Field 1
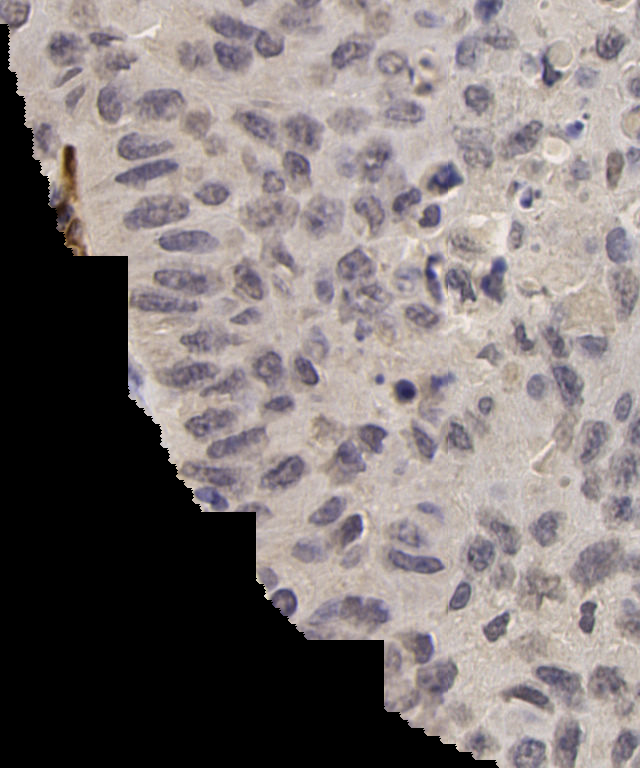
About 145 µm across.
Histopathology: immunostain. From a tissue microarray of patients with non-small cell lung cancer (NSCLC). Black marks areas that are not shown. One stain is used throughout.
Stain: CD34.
{"tissue": "tumor"}
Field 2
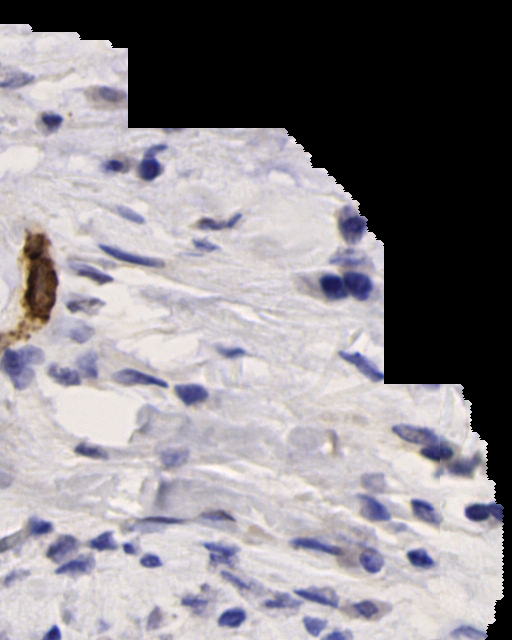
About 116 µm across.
{"tissue": "stroma"}
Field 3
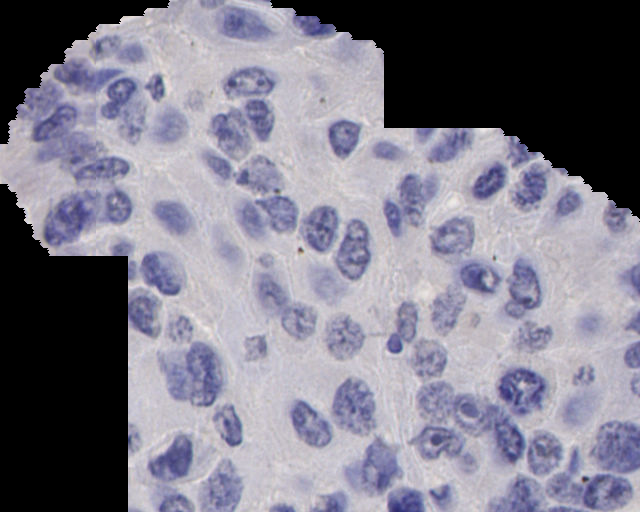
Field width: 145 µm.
{"tissue": "tumor"}
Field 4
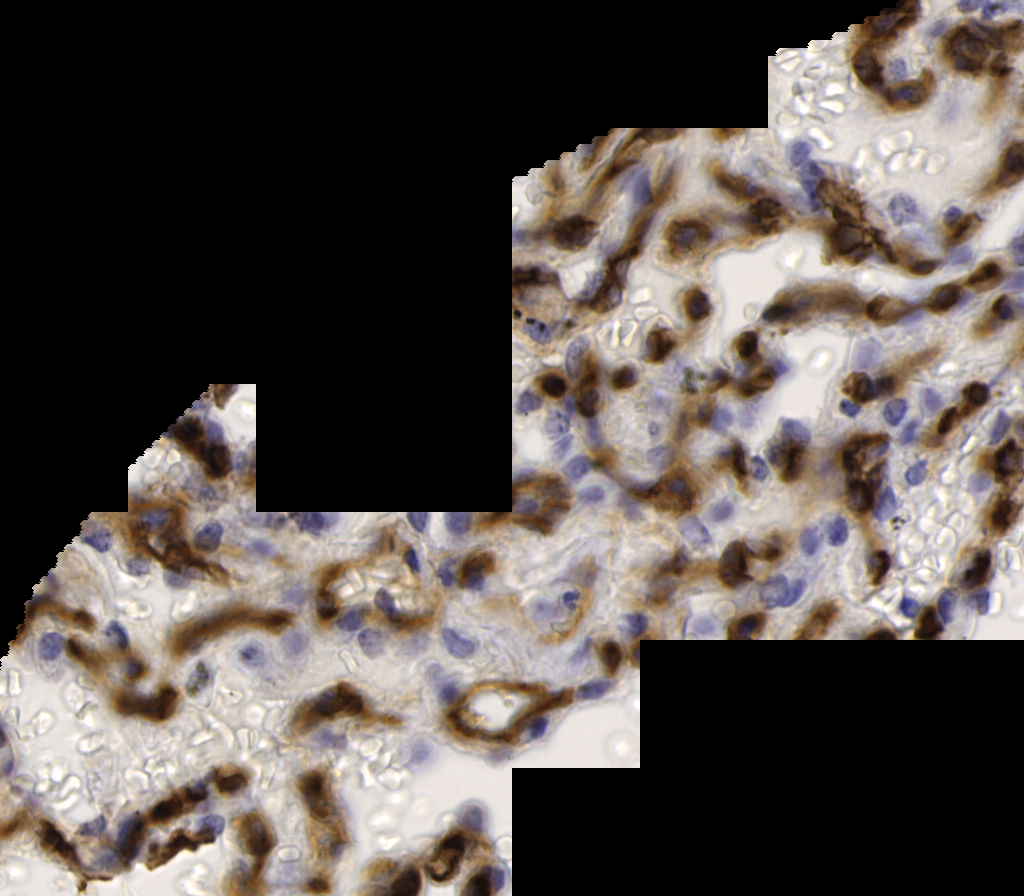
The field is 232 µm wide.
{"tissue": "alveoli"}
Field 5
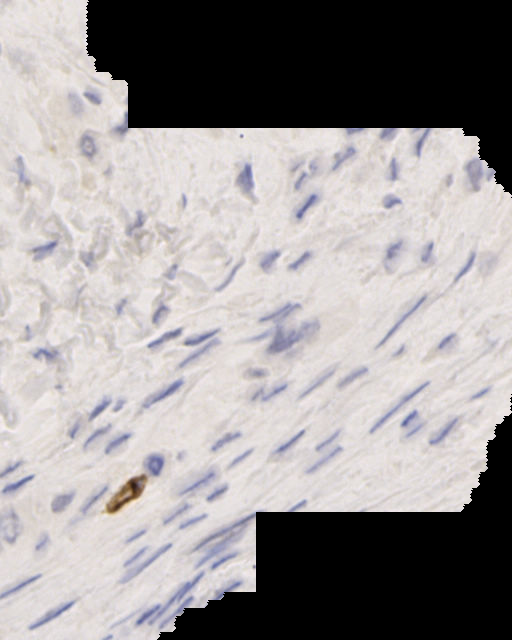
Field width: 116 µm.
{"tissue": "stroma"}